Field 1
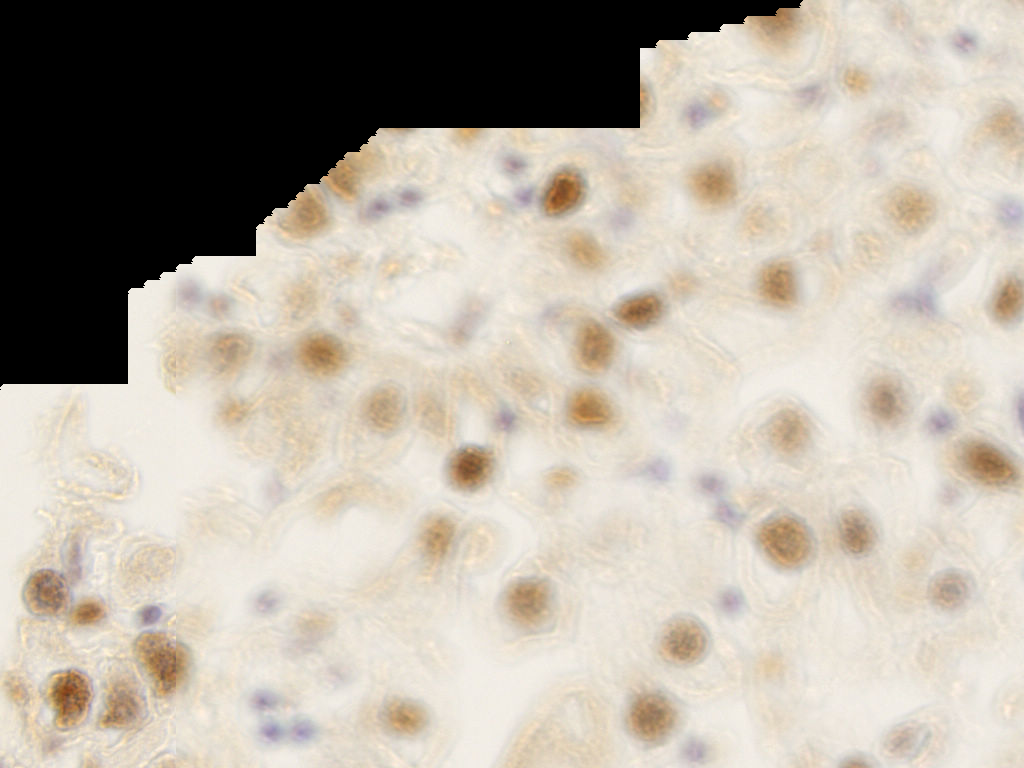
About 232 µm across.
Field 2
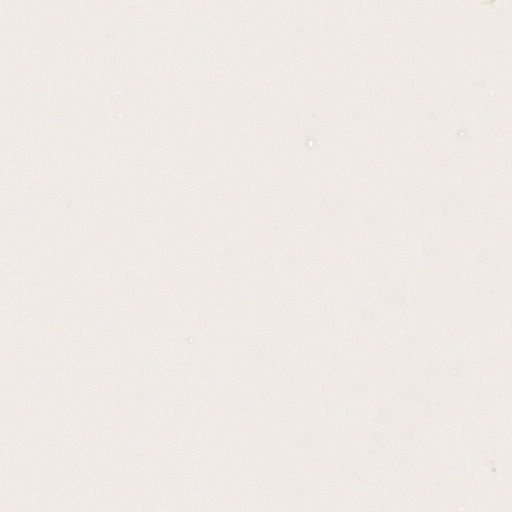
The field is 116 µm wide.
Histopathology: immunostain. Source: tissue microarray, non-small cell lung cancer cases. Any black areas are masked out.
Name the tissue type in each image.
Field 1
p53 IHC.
Tumor tissue.
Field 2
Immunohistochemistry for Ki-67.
Background.